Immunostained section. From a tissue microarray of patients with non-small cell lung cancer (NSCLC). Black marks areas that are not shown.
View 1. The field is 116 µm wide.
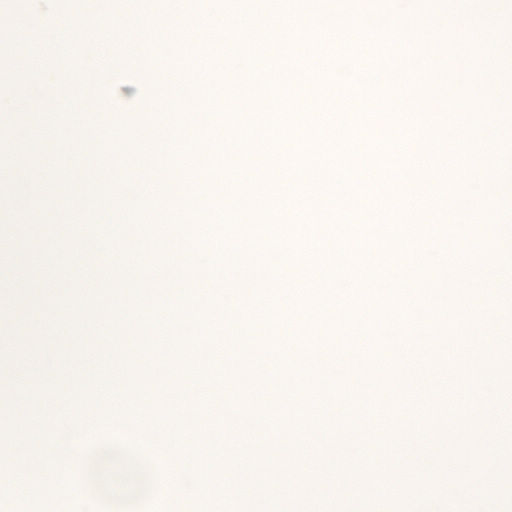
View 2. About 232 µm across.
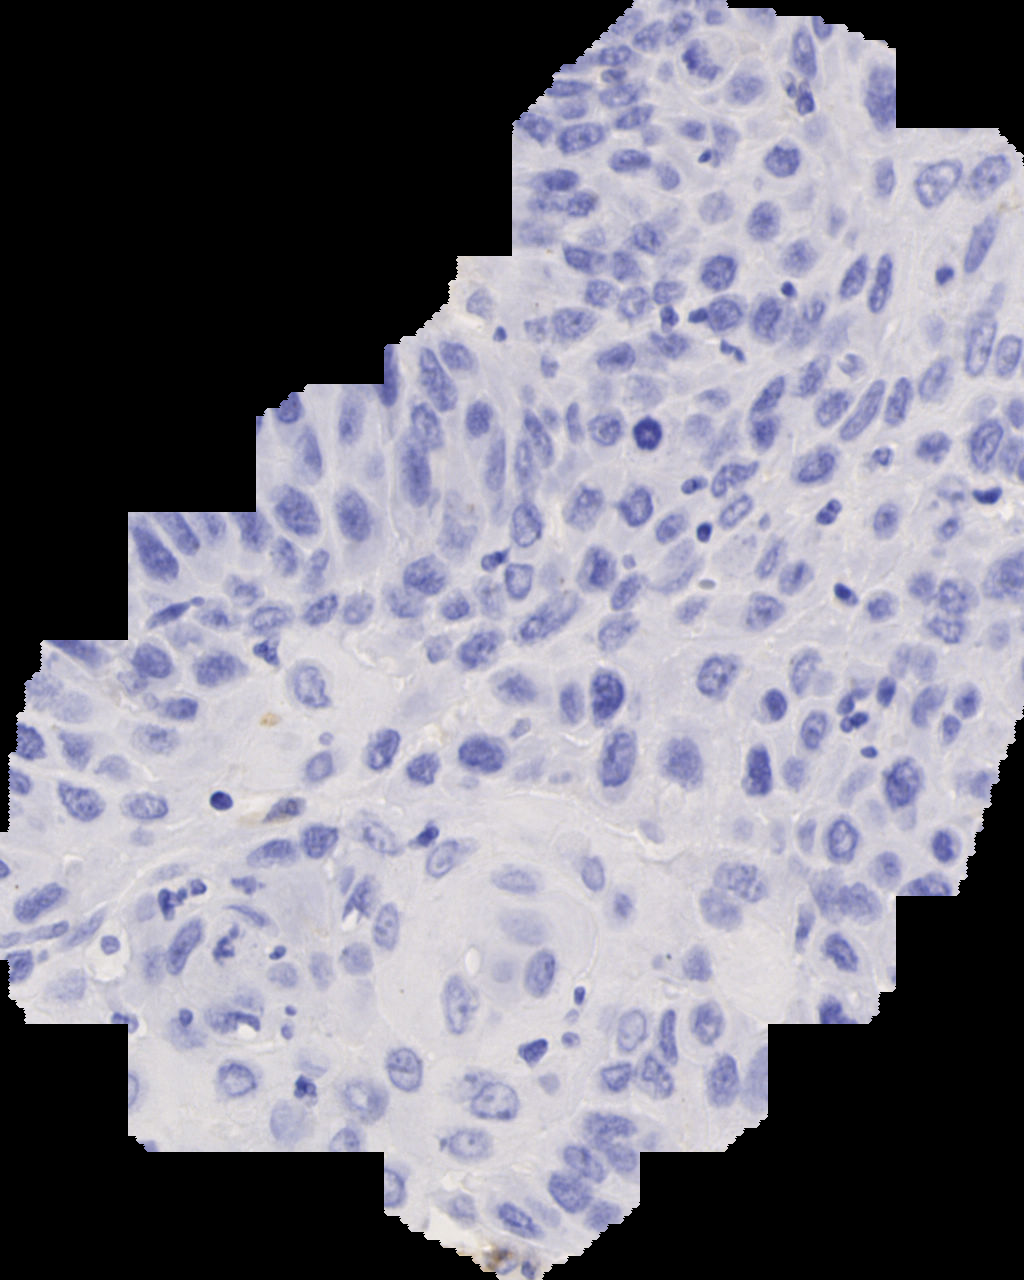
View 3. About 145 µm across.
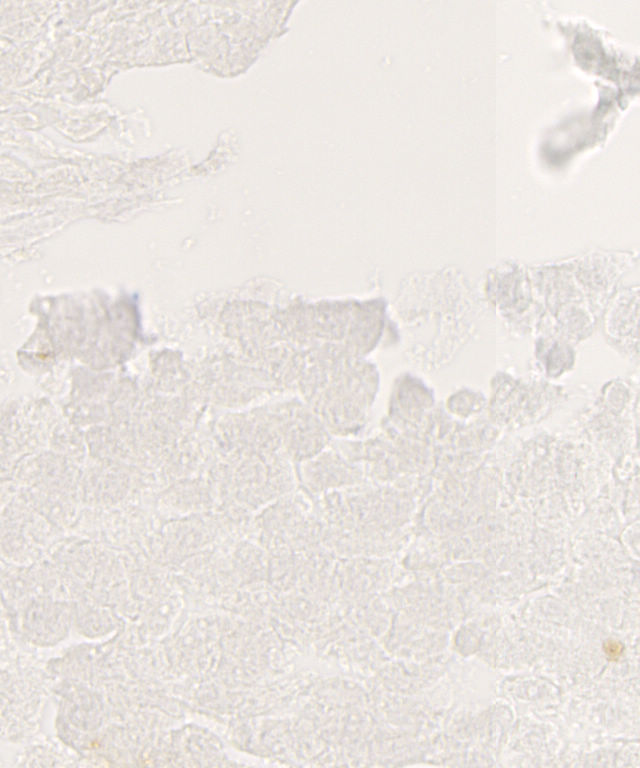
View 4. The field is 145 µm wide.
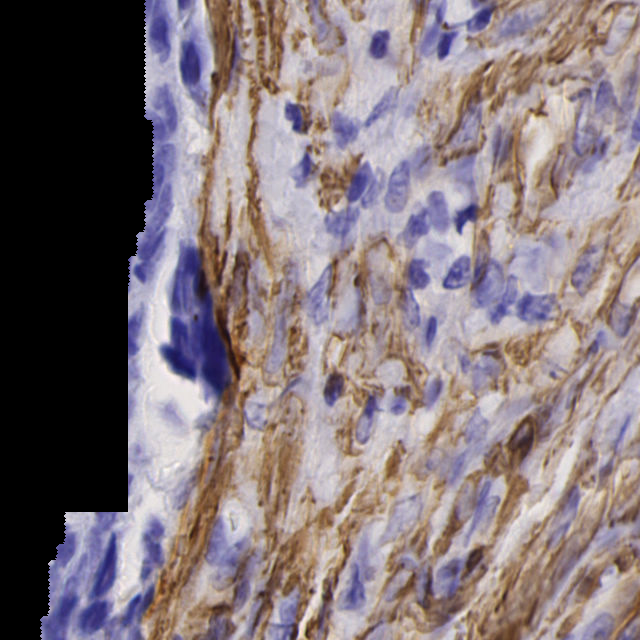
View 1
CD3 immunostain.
Labeled "background".
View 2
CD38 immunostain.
The field consists mainly of tumor.
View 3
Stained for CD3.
Necrotic tissue.
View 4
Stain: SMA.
The region was marked as stromal tissue.